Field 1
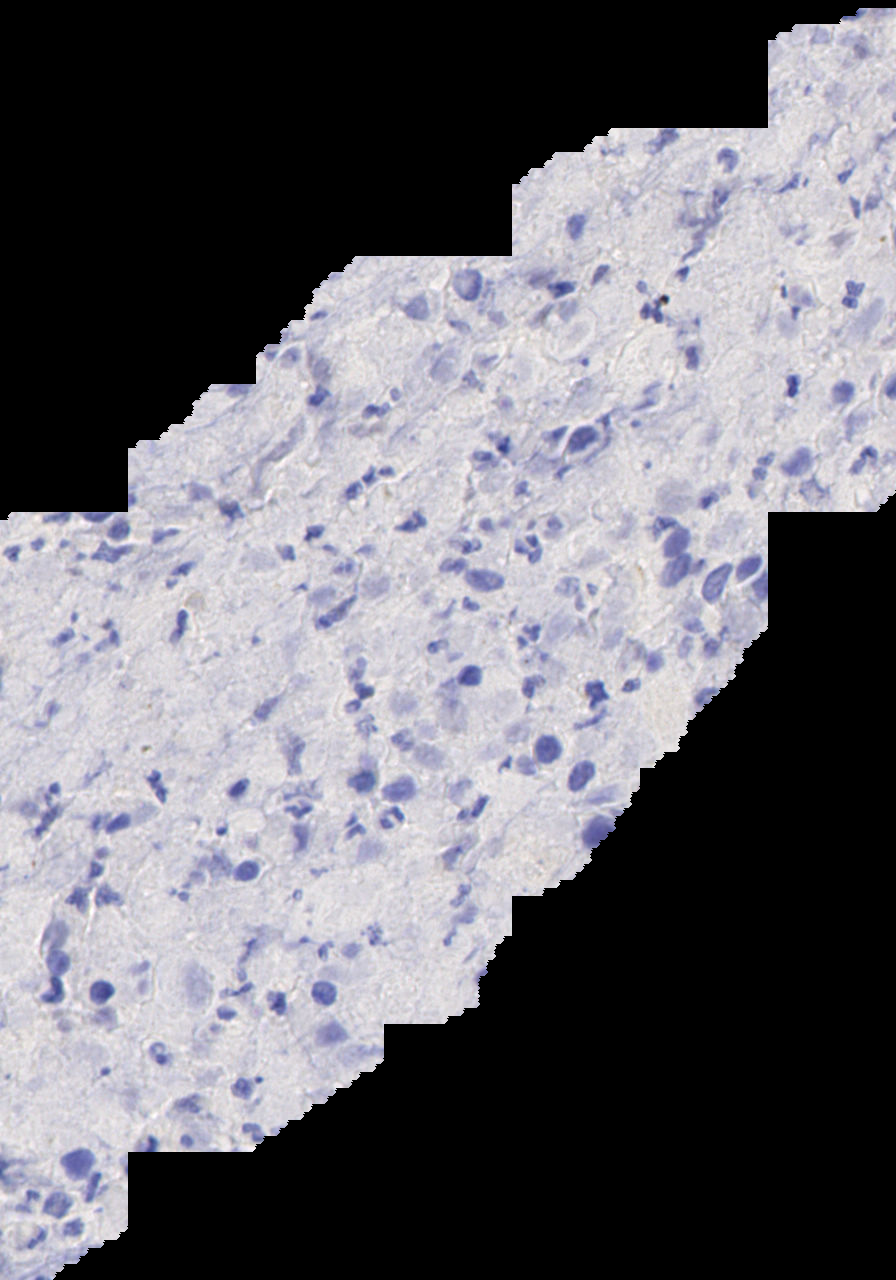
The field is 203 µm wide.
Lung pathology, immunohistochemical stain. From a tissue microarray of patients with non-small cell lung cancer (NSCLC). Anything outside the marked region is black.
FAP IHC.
The region was marked as stromal tissue.
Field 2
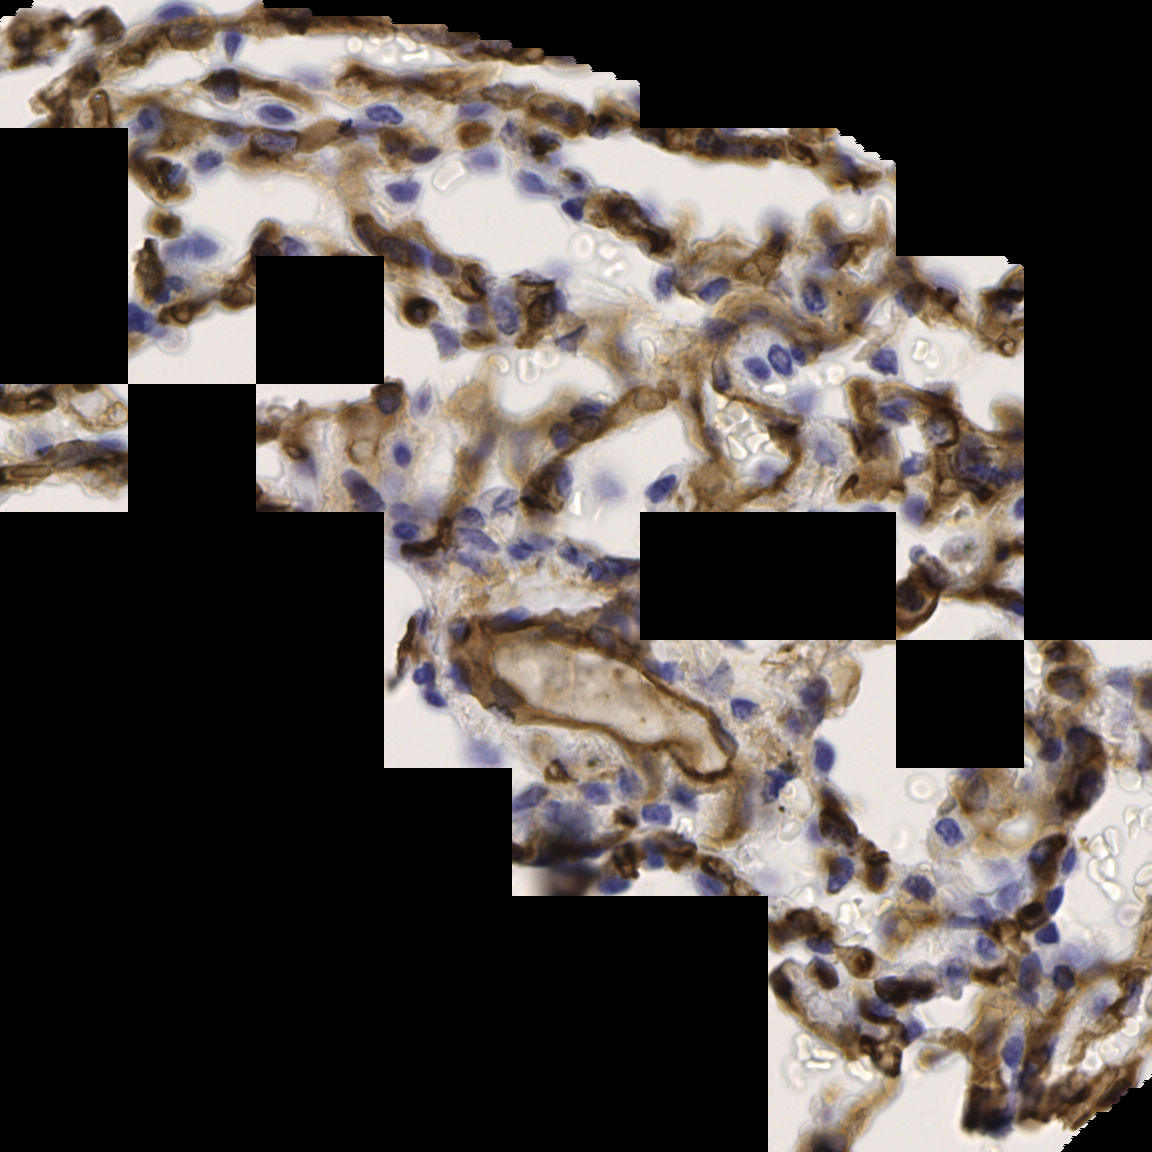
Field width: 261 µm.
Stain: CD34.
Alveolar tissue.